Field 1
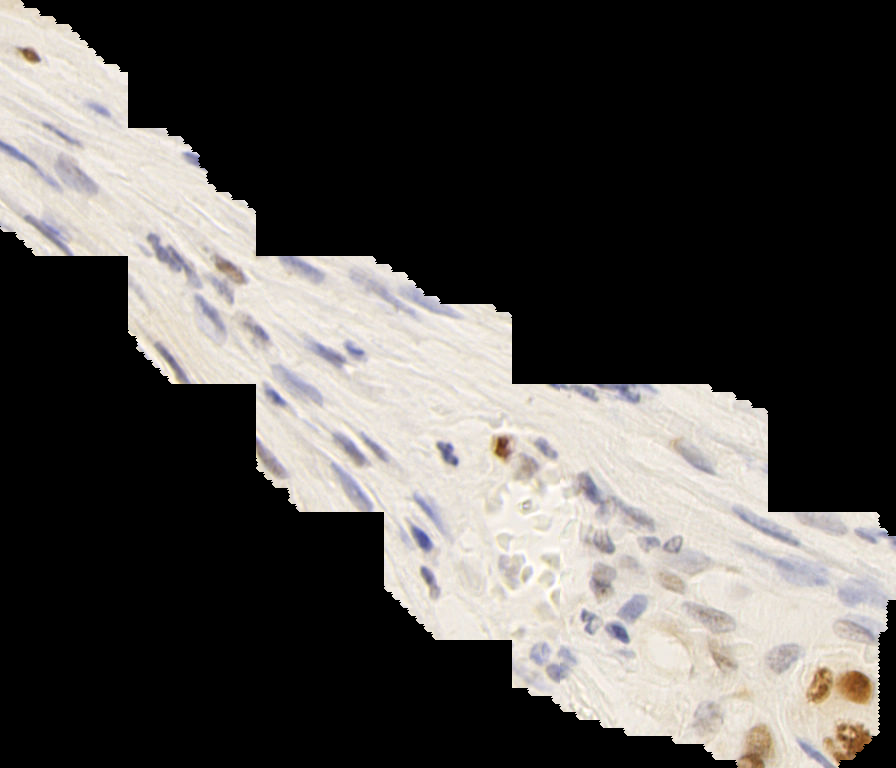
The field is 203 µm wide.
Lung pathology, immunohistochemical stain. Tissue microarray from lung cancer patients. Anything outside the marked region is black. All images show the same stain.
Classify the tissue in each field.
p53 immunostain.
Stroma.
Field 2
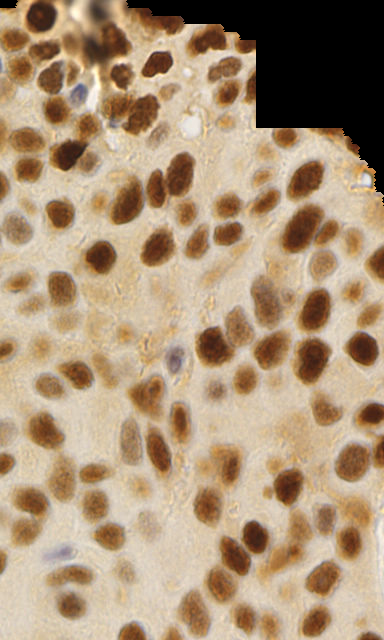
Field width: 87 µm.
Tumor.